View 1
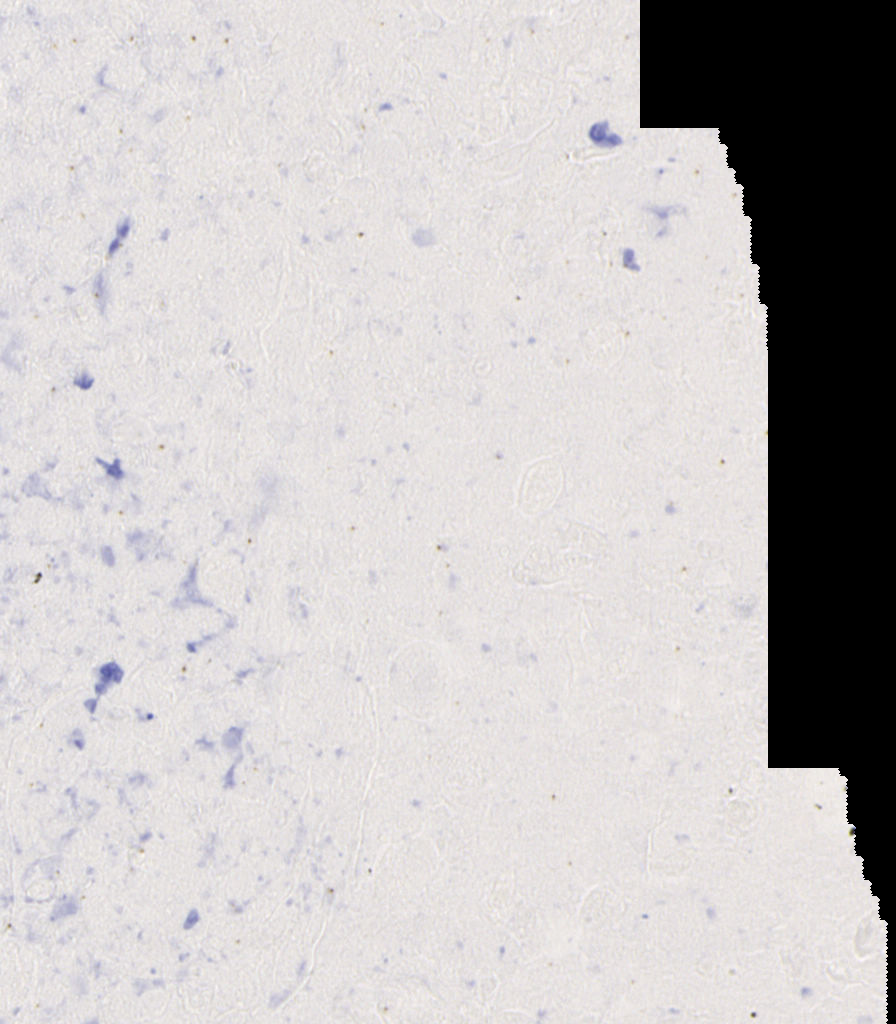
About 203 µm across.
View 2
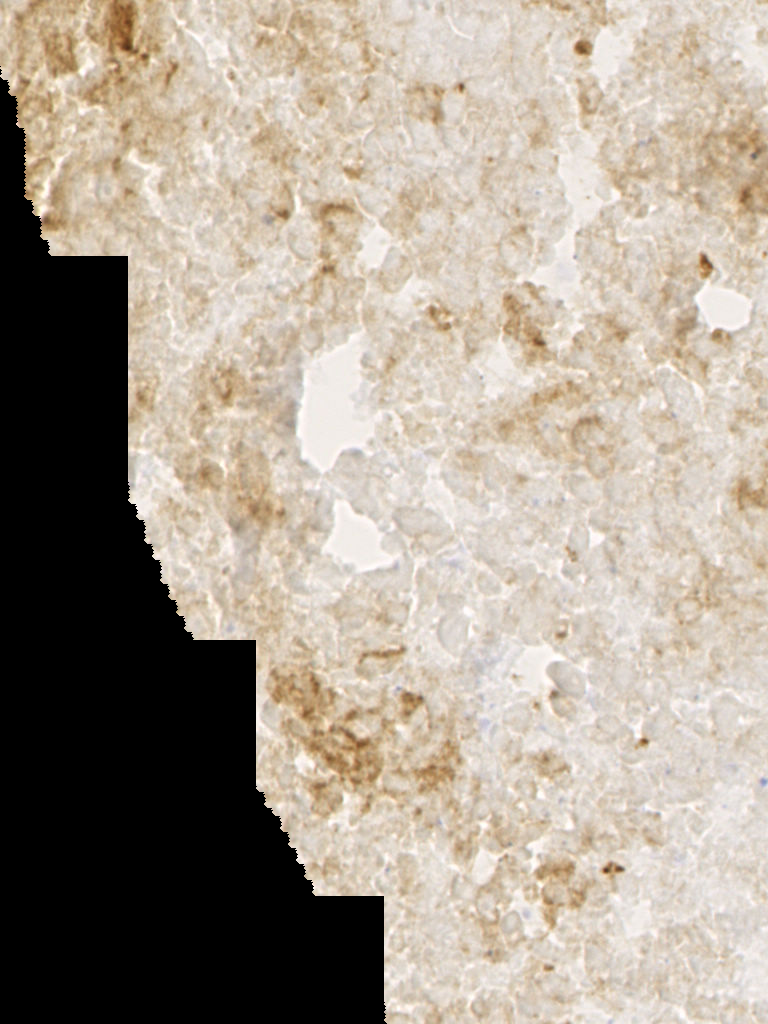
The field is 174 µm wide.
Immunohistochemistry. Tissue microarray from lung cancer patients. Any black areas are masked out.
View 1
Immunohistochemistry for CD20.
Predominantly necrosis.
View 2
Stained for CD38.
The field consists mainly of necrosis.